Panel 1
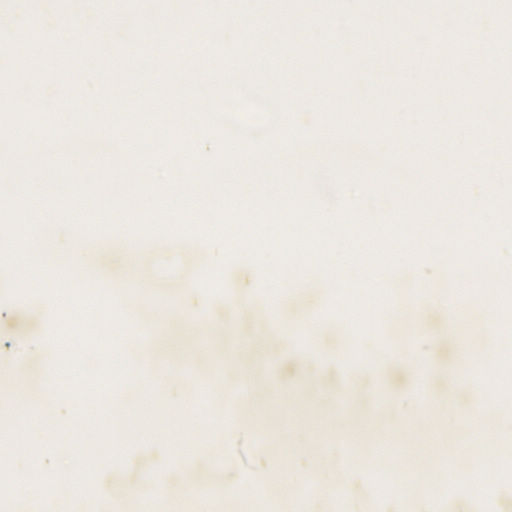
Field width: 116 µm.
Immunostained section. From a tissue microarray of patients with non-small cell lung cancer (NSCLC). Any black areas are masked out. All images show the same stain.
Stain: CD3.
Labeled "background".
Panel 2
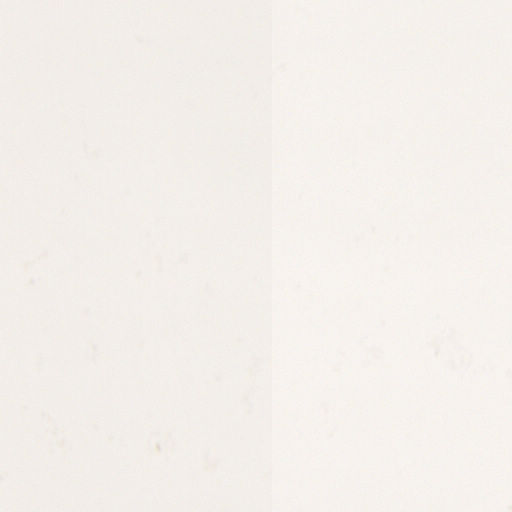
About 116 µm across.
Tissue type: background.